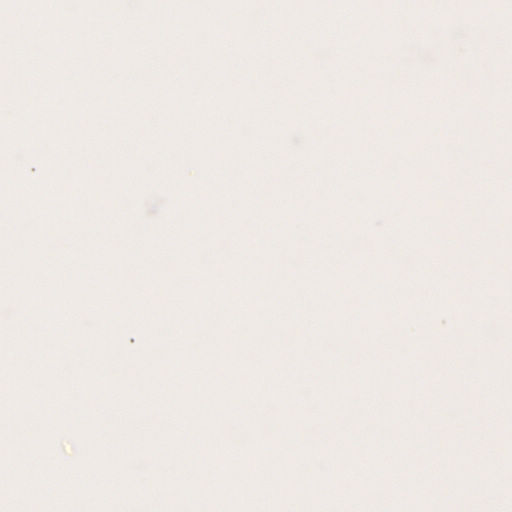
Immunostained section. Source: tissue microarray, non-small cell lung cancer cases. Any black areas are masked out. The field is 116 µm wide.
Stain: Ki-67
Tissue: background